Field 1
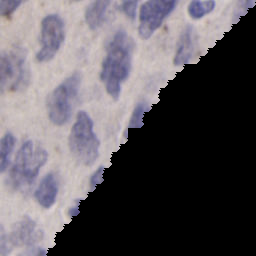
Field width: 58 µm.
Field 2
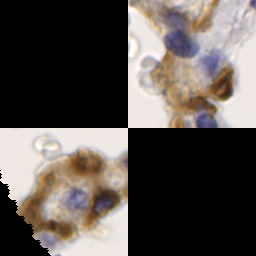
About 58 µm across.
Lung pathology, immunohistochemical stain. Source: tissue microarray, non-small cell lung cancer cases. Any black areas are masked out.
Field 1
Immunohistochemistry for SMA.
{"tissue": "tumor"}
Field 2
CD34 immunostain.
{"tissue": "alveoli"}